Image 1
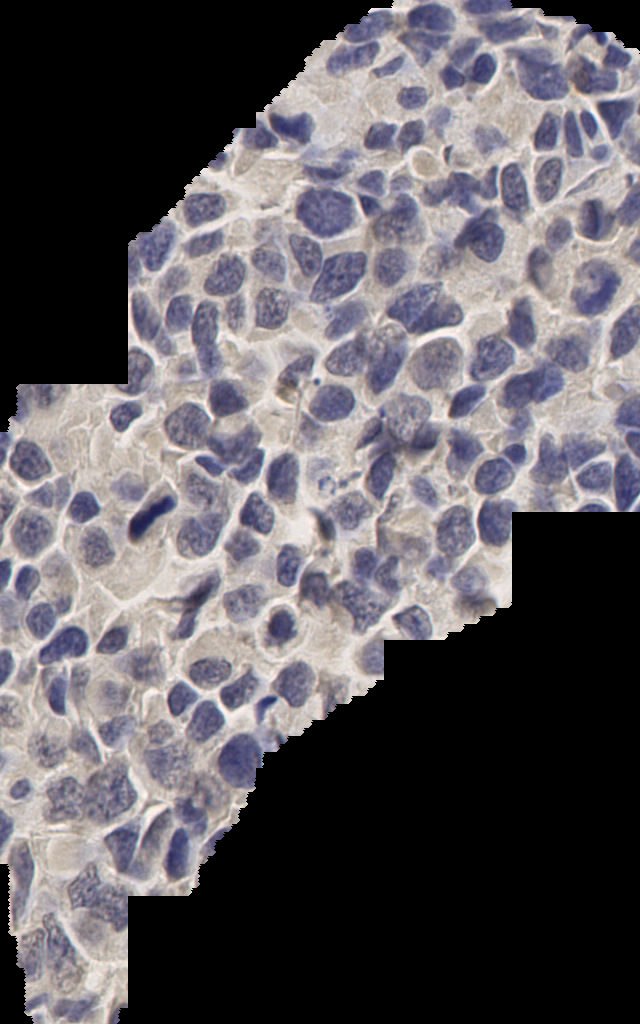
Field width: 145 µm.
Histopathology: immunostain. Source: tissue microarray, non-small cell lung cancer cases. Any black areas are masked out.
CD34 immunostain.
This field shows tumor tissue.
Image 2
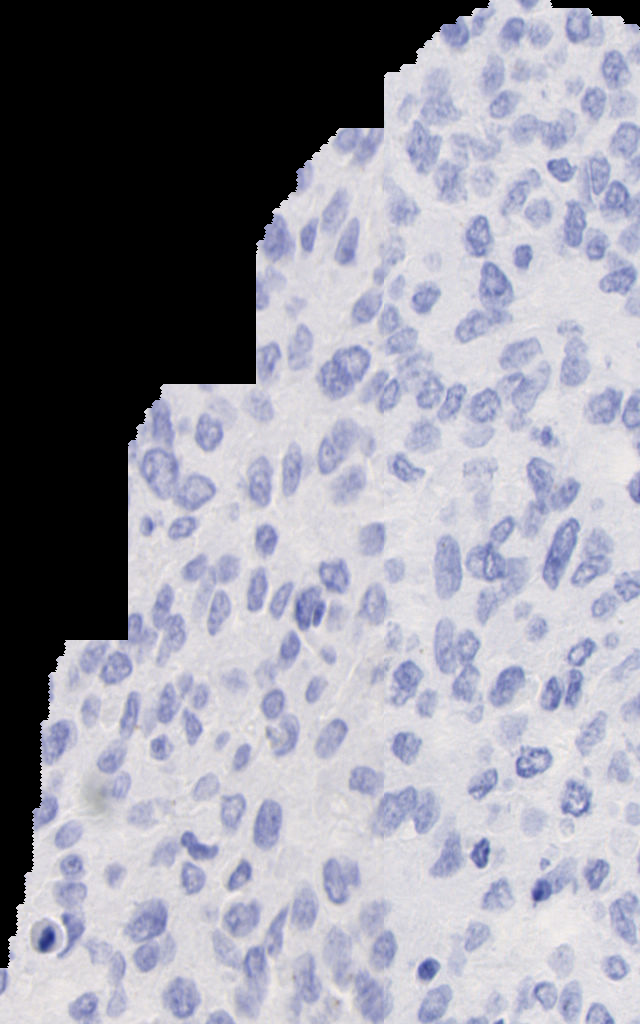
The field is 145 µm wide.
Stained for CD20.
Tumor tissue.